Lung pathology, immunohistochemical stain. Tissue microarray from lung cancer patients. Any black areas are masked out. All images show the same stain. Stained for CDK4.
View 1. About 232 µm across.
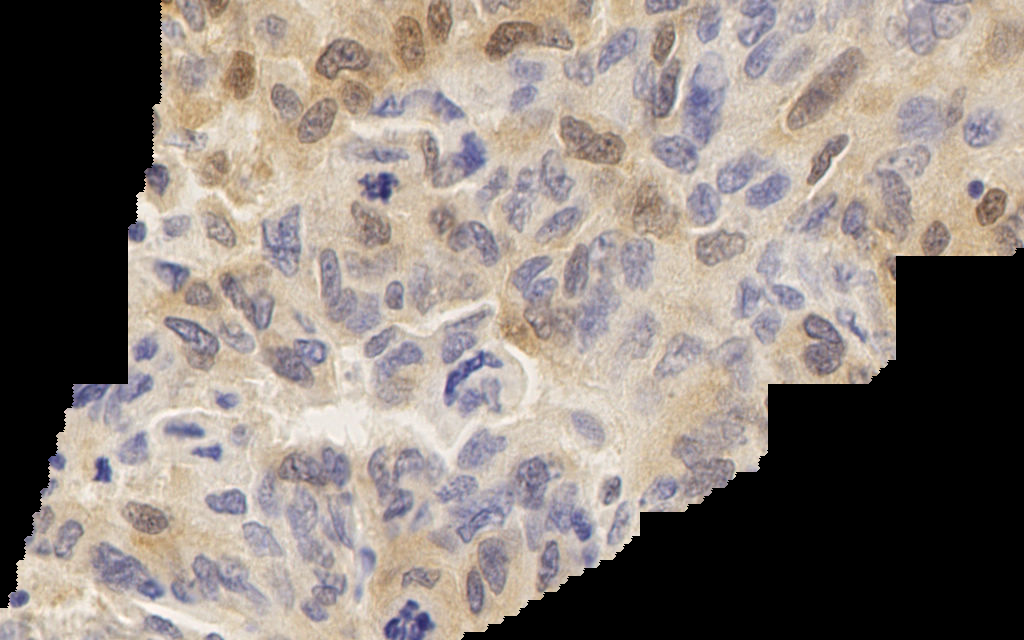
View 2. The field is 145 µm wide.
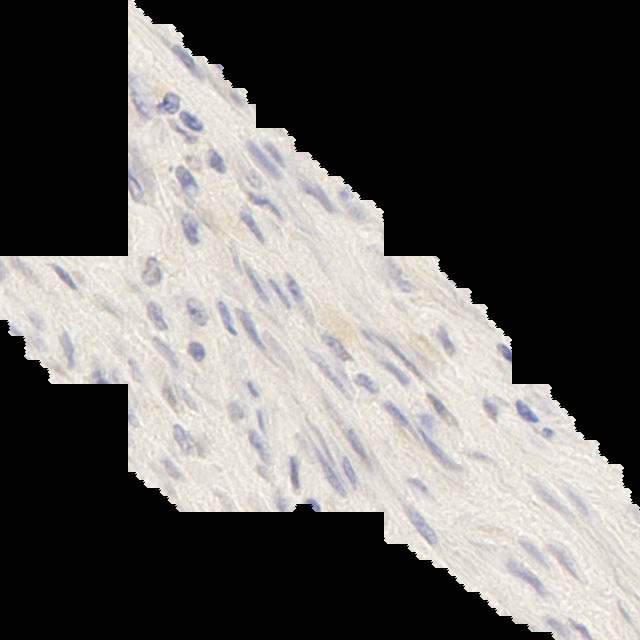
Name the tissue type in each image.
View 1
Tumor.
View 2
Stromal tissue.